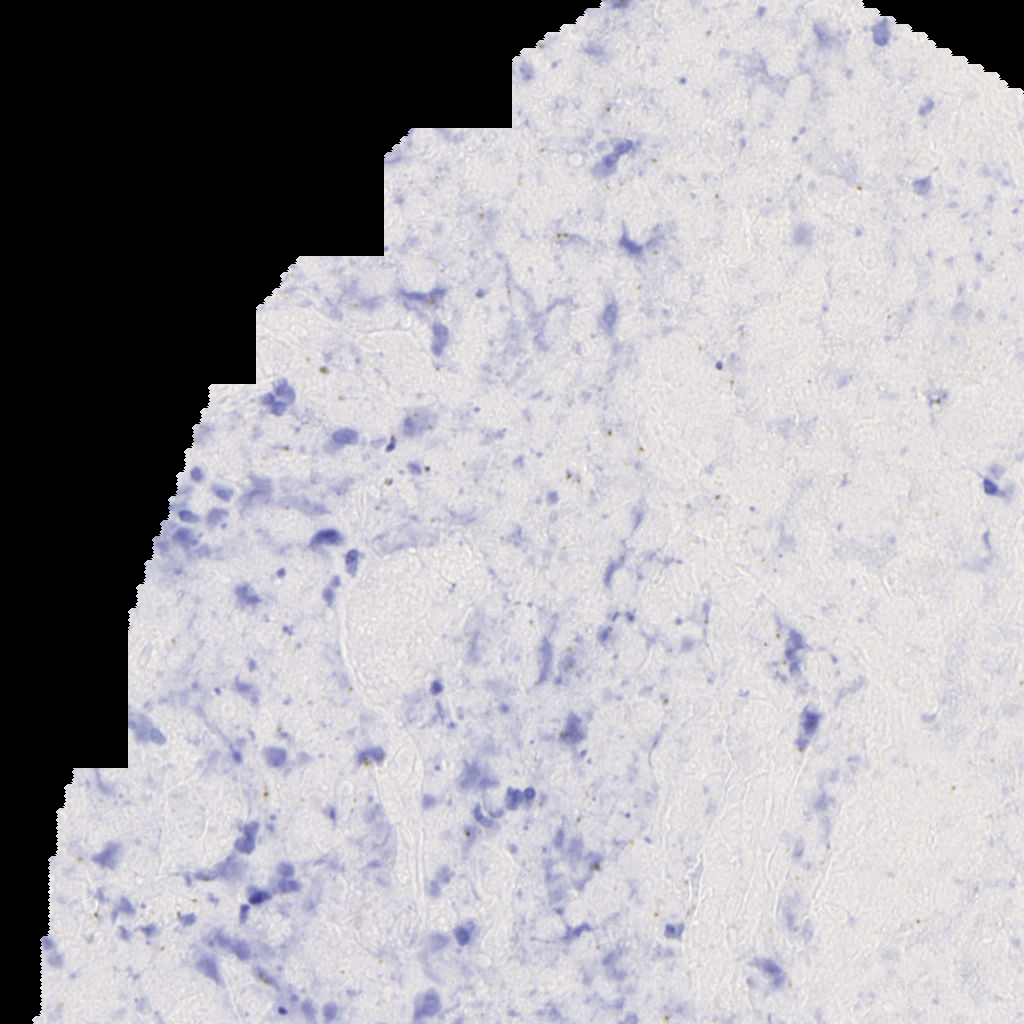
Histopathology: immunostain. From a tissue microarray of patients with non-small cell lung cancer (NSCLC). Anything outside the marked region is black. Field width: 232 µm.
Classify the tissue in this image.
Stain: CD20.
Necrosis.